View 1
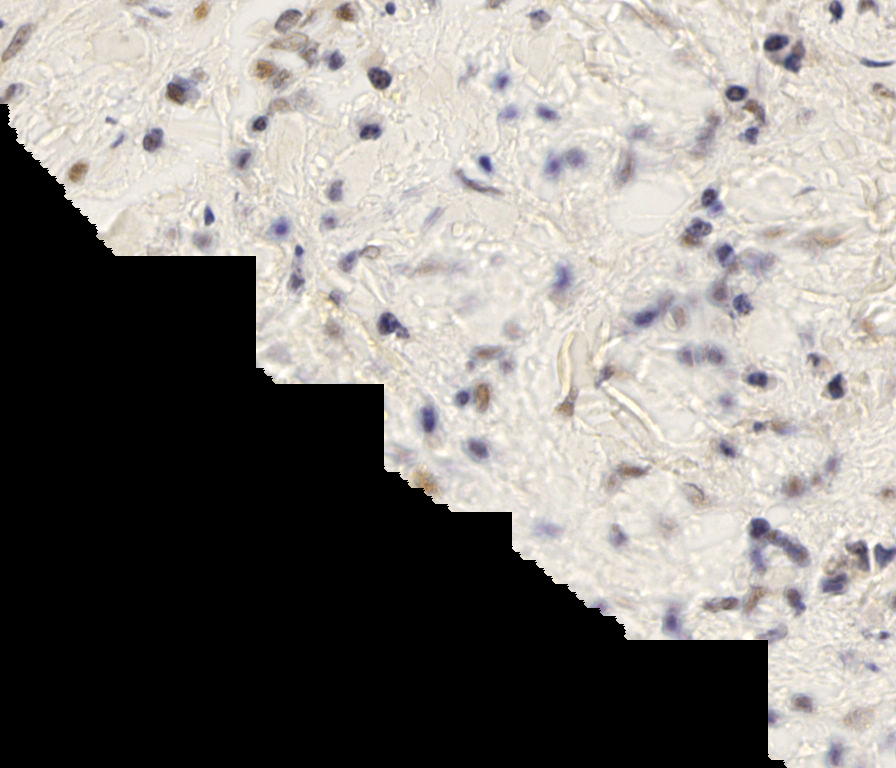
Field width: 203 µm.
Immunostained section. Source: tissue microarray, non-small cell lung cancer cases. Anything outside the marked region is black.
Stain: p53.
{"tissue": "stroma"}
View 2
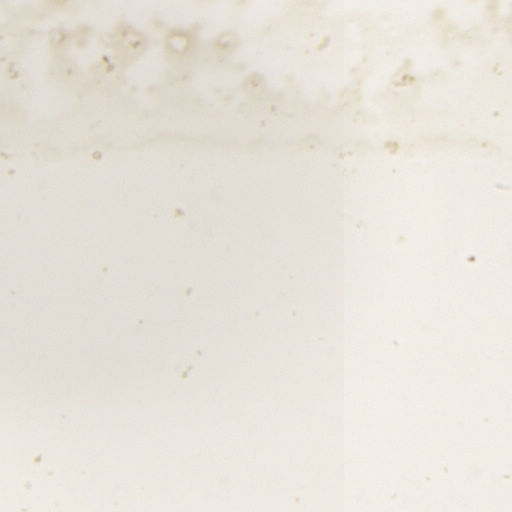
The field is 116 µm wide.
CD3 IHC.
{"tissue": "background"}